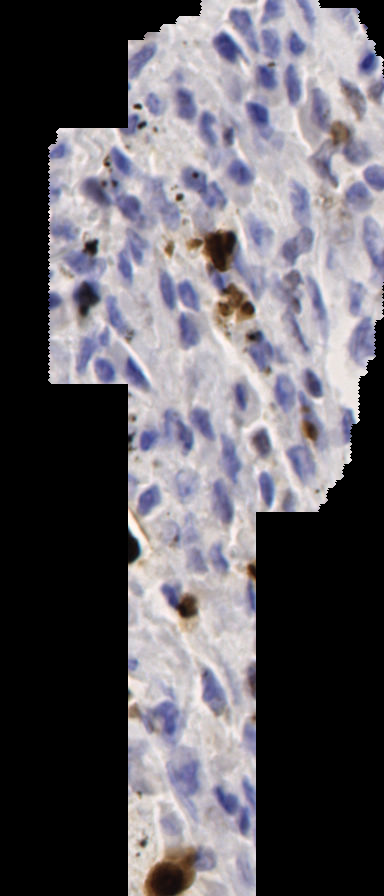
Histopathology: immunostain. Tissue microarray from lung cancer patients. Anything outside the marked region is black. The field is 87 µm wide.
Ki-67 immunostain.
This field shows stromal tissue.